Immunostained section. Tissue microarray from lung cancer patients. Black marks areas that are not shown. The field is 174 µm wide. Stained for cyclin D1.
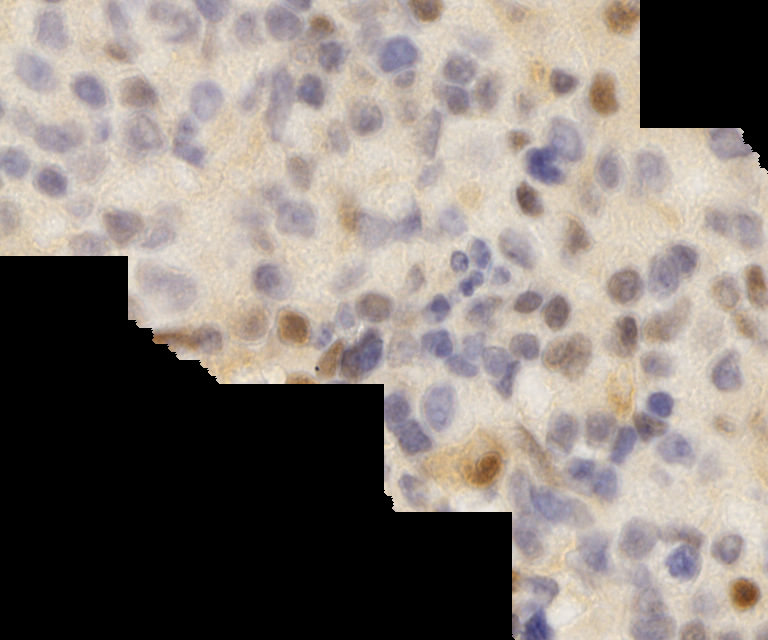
Tissue: tumor